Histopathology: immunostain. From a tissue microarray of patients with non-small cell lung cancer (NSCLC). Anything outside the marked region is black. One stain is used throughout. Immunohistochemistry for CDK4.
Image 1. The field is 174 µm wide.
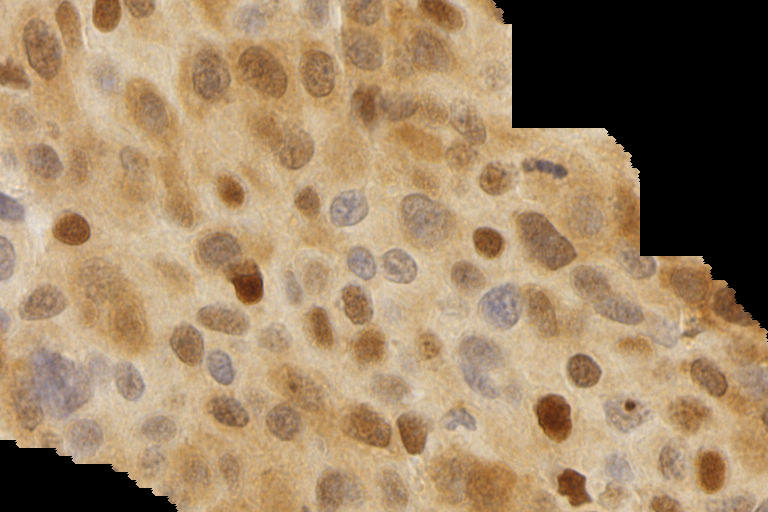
The region was marked as tumor.
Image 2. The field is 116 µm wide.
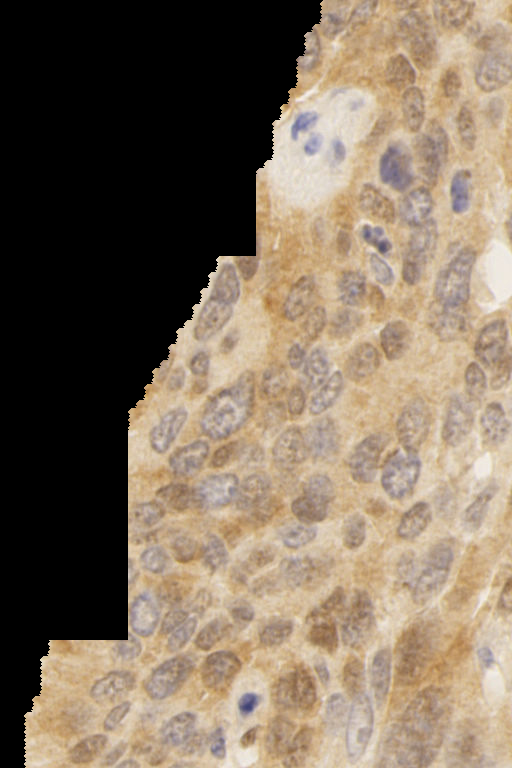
The field consists mainly of tumor.
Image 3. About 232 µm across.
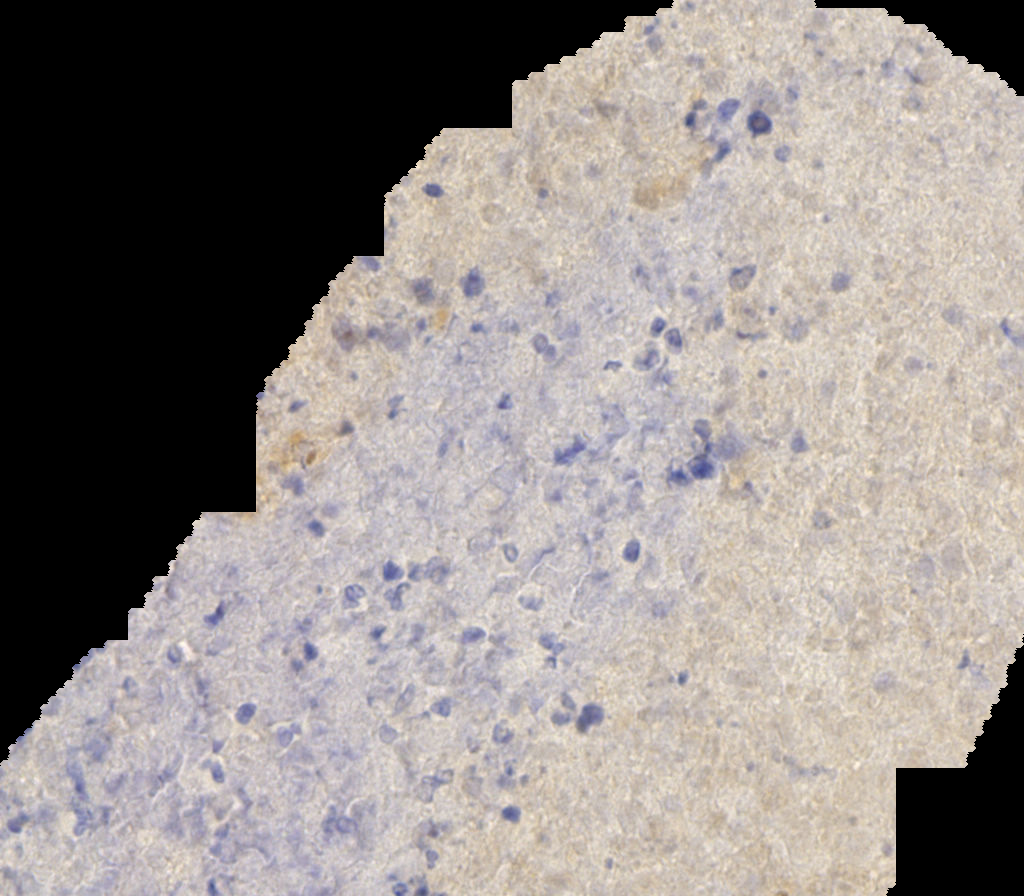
The field consists mainly of necrosis.